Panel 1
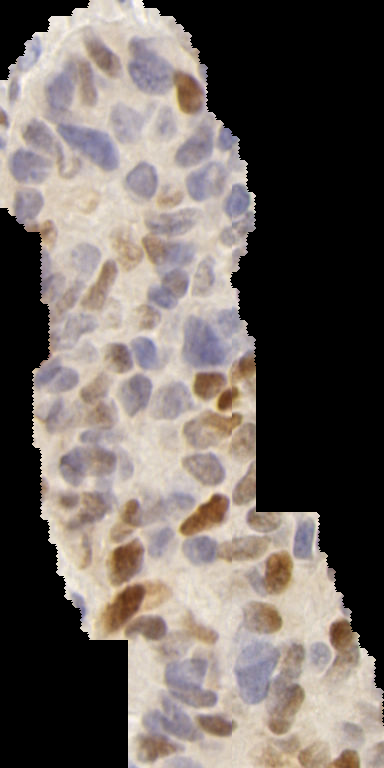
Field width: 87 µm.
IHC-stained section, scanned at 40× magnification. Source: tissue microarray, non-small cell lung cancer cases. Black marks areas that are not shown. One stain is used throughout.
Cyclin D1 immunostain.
{"tissue": "tumor"}
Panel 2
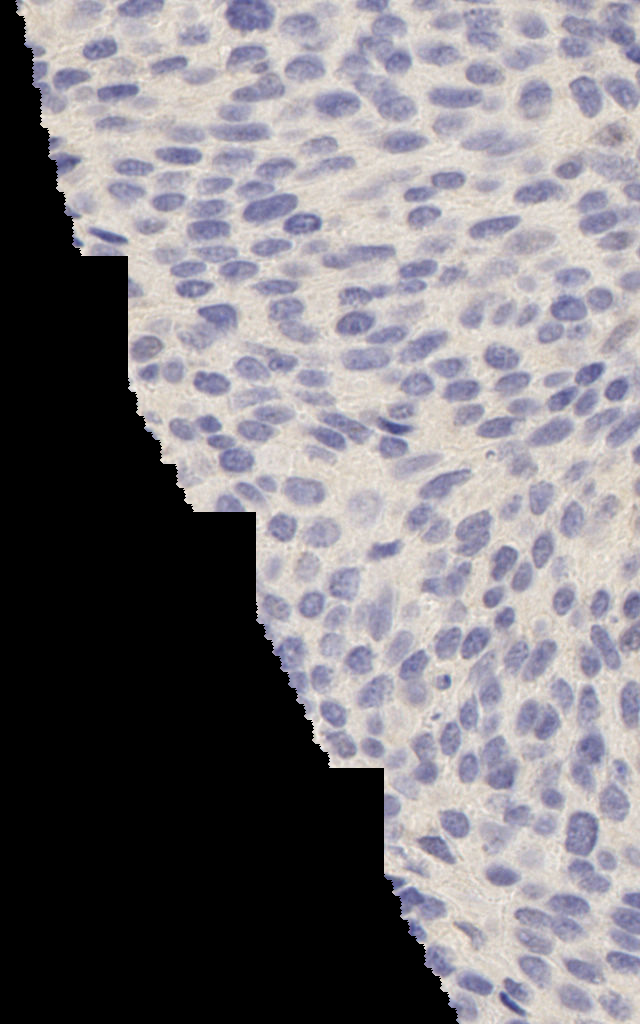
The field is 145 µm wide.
{"tissue": "tumor"}
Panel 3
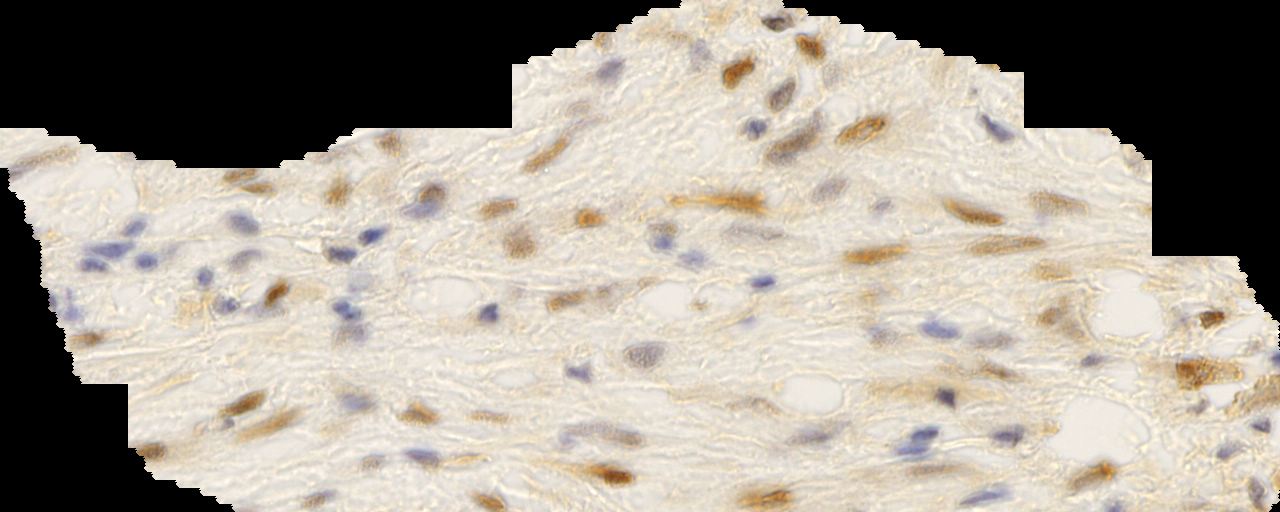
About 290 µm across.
{"tissue": "stroma"}
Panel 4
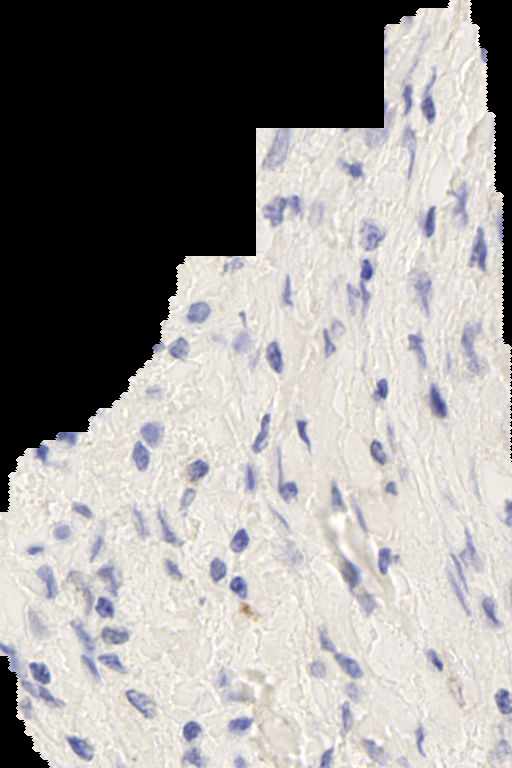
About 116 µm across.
{"tissue": "stroma"}